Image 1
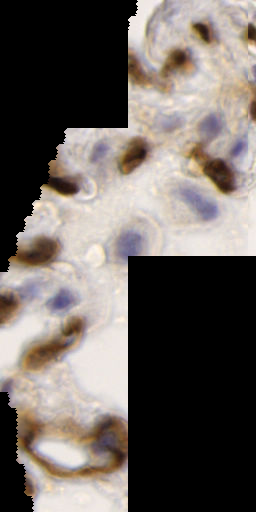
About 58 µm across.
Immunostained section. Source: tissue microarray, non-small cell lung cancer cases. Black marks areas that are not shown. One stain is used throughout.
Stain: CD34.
This field shows alveoli.
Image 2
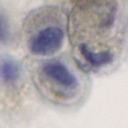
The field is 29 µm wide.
Predominantly alveoli.
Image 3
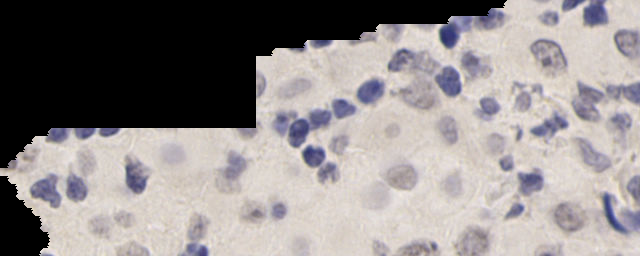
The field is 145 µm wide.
Tissue type: tumor cells.